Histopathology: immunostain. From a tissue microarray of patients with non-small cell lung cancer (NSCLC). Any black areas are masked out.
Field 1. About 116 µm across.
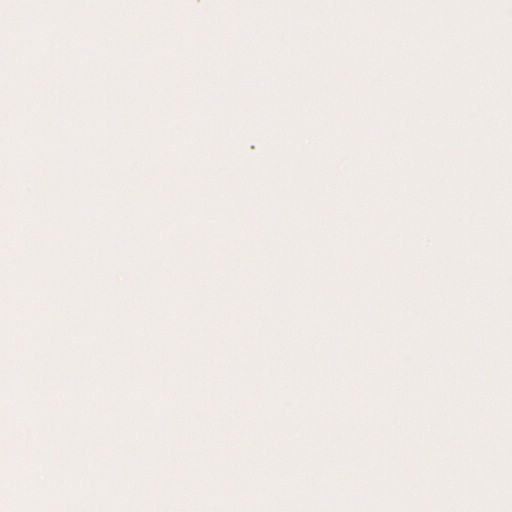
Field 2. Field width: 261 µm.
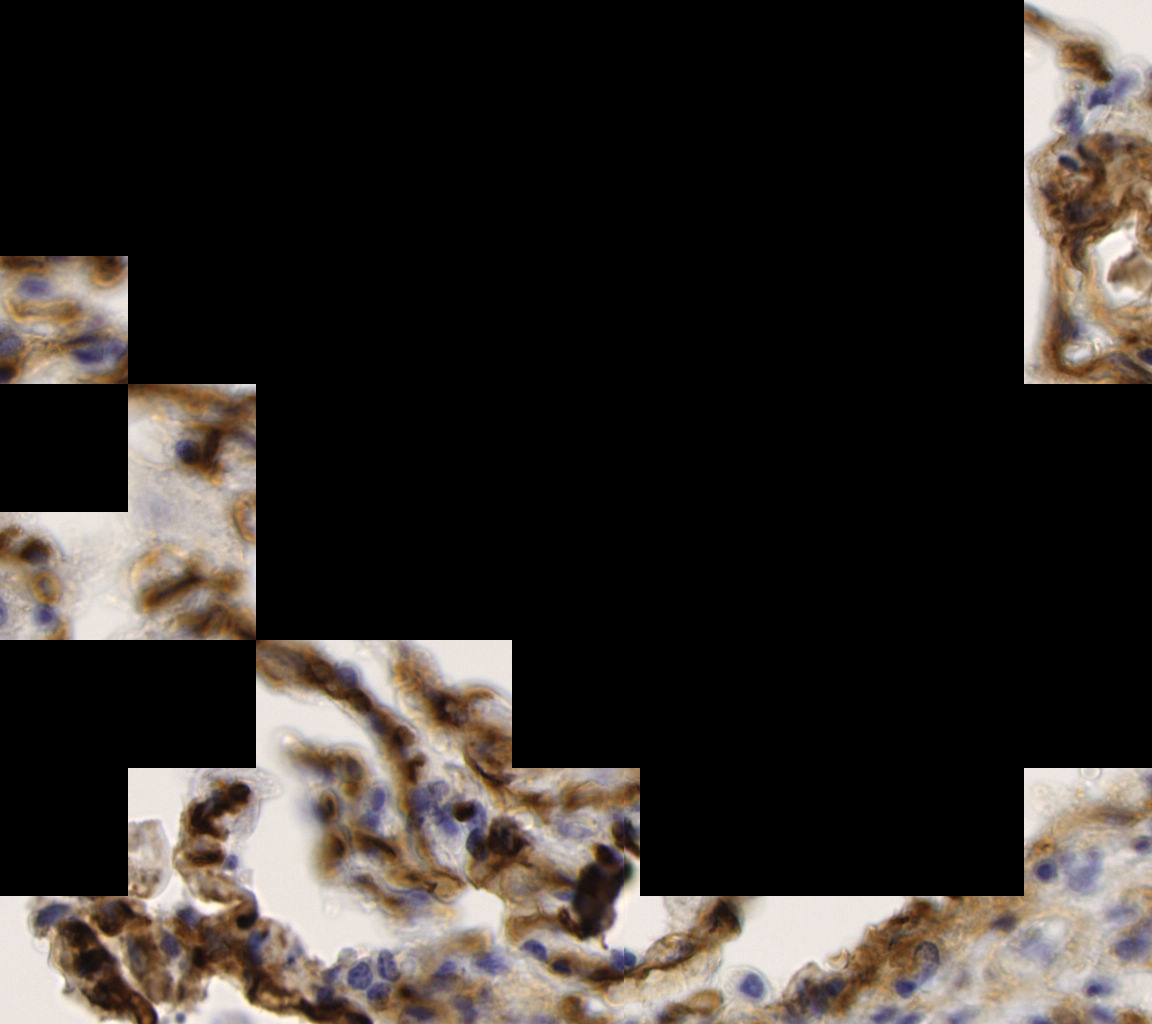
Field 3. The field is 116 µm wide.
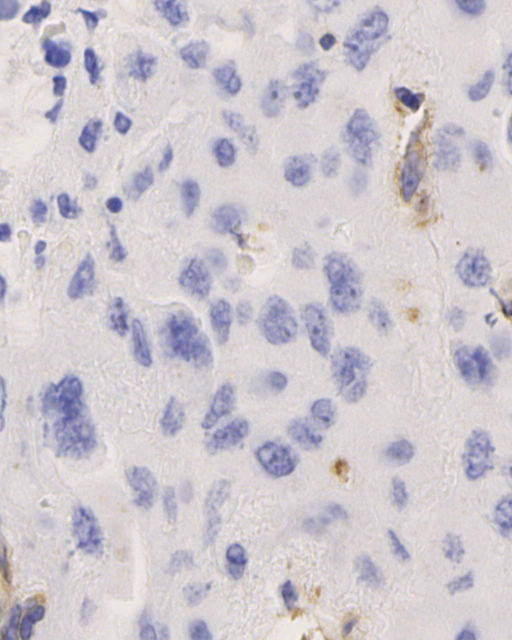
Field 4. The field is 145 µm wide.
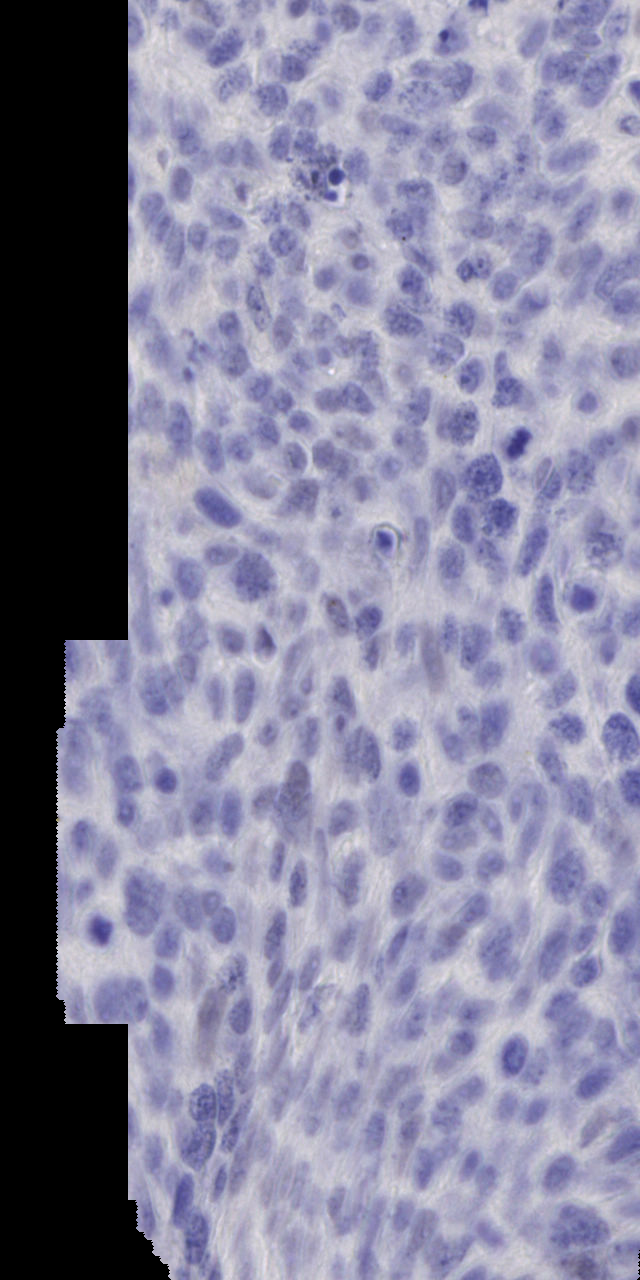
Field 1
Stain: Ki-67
Tissue: background
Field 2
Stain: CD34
Tissue: alveoli
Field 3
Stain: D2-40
Tissue: tumor
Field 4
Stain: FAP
Tissue: tumor